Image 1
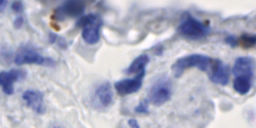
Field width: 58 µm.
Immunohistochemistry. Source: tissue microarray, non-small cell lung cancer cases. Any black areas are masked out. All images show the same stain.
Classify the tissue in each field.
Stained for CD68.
Alveolar tissue.
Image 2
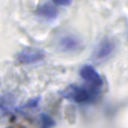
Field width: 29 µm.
Alveolar tissue.